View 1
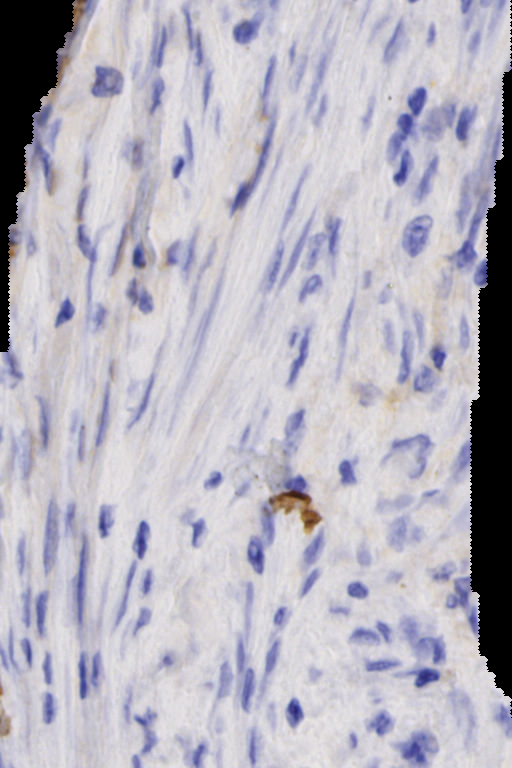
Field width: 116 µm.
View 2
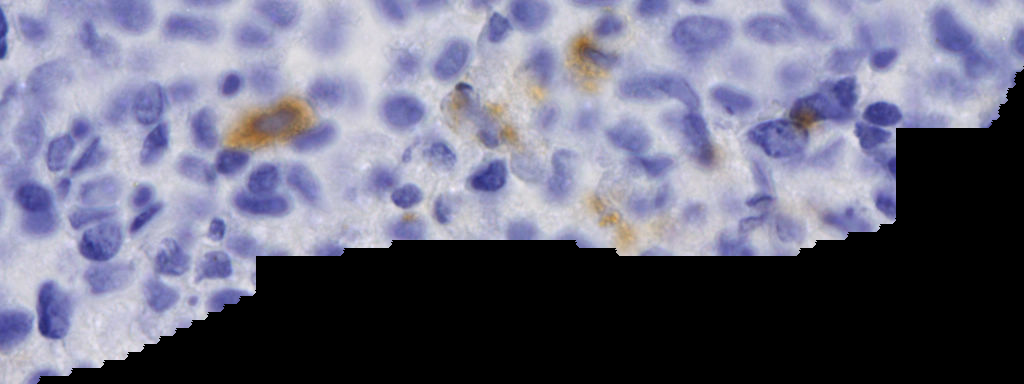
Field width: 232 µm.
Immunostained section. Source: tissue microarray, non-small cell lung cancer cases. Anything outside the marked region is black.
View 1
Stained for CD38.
Predominantly stromal tissue.
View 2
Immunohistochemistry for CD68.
The field consists mainly of tumor.